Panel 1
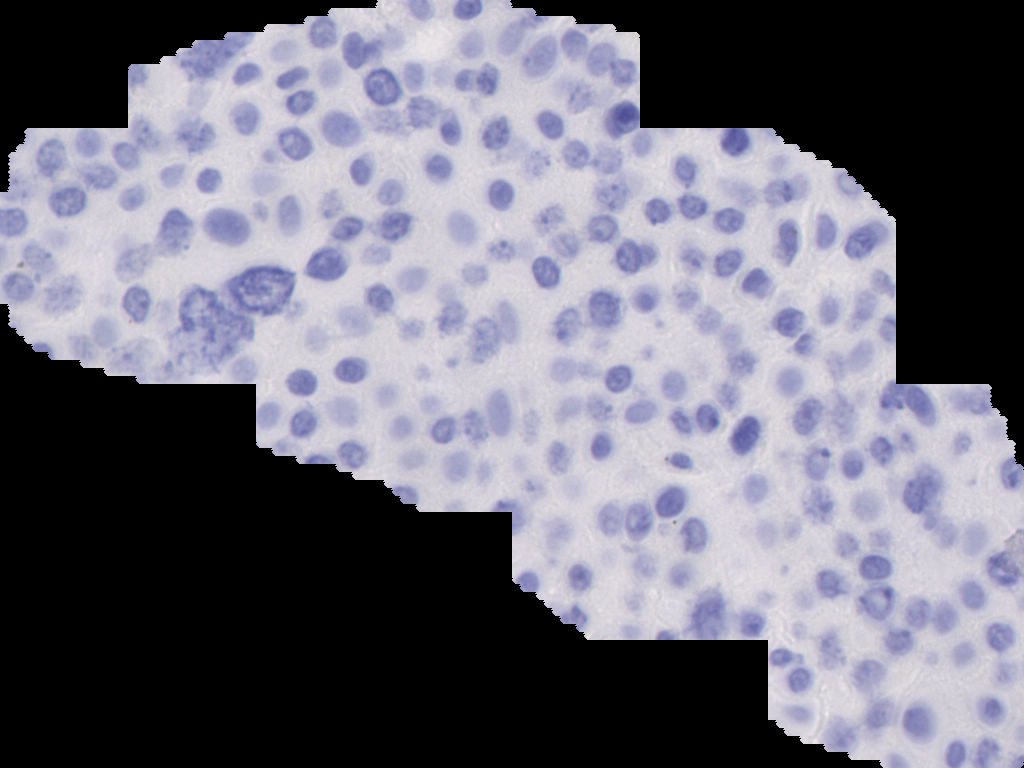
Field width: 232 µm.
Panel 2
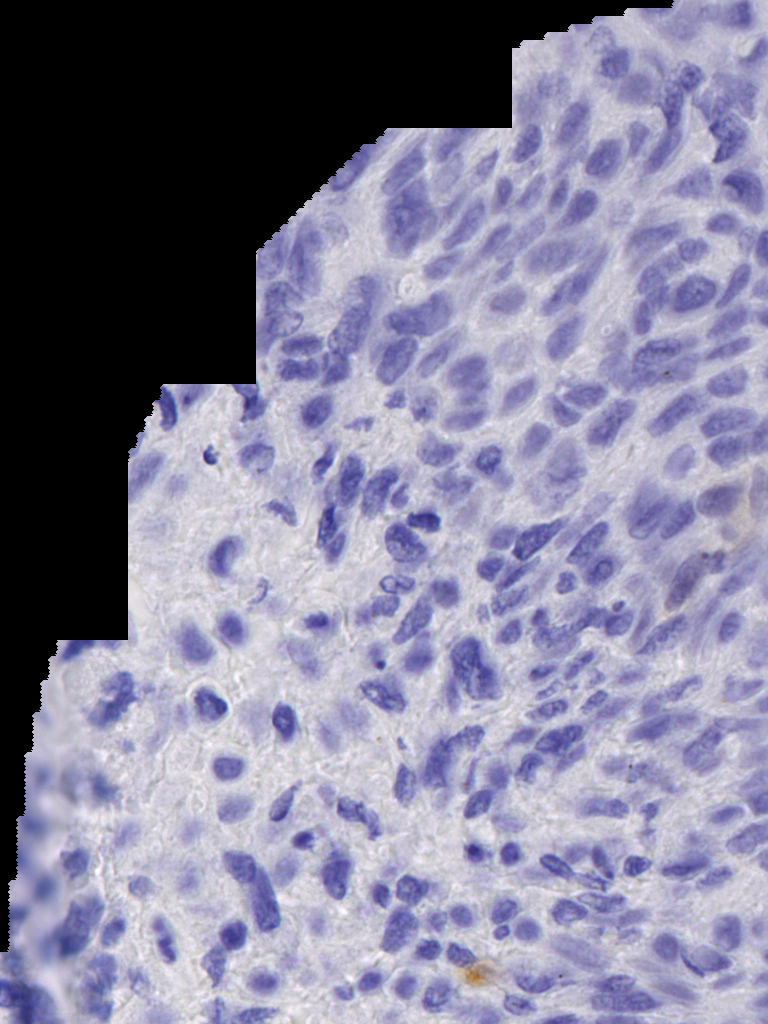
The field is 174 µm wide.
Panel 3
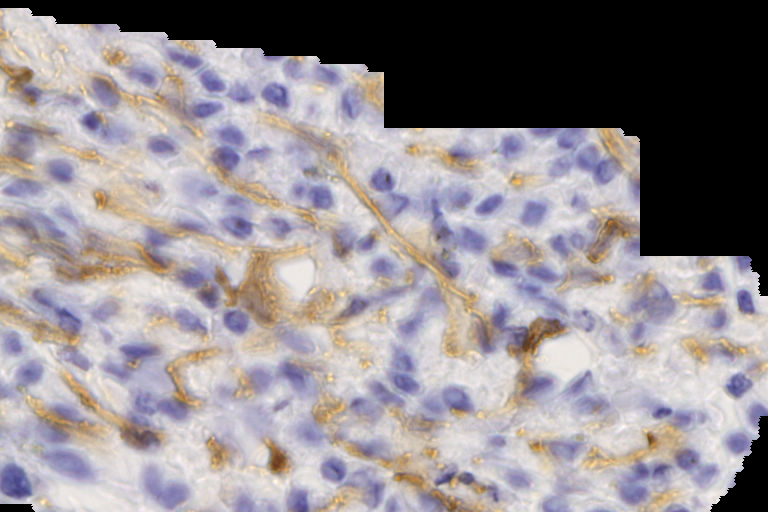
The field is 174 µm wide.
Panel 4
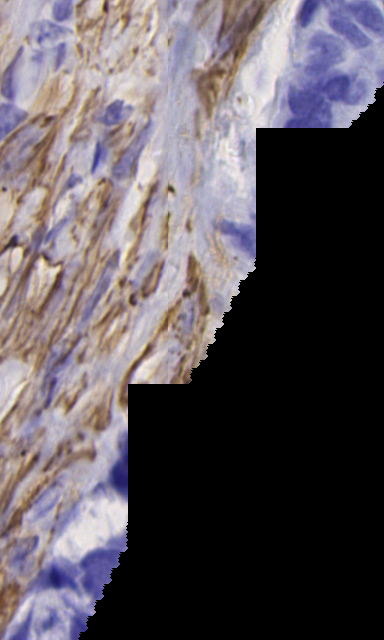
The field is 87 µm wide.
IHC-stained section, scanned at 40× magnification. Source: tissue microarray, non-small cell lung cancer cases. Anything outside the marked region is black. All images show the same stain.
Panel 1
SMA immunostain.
{"tissue": "tumor"}
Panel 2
{"tissue": "tumor"}
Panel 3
{"tissue": "stroma"}
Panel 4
{"tissue": "stroma"}